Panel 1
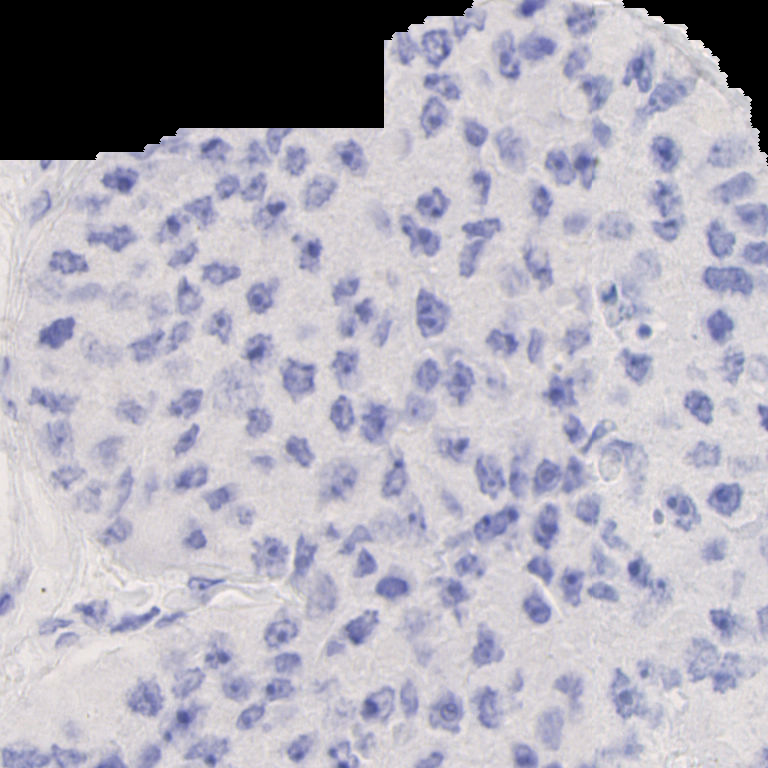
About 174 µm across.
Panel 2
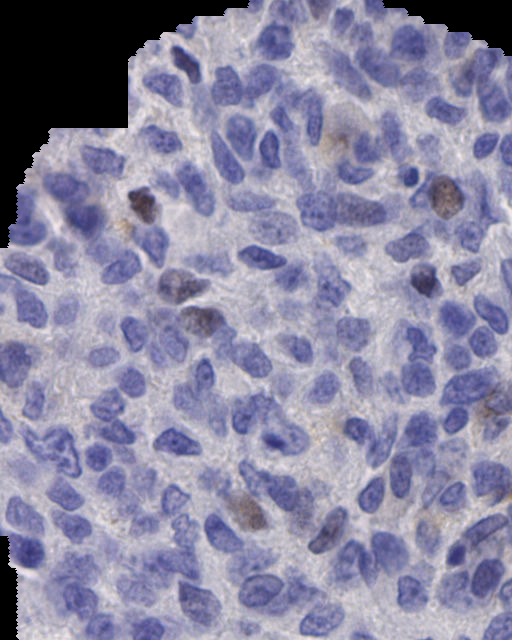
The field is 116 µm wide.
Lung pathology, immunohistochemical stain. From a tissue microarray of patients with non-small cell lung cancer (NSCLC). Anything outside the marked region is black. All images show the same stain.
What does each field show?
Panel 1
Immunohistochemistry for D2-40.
Tumor cells.
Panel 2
Tumor cells.